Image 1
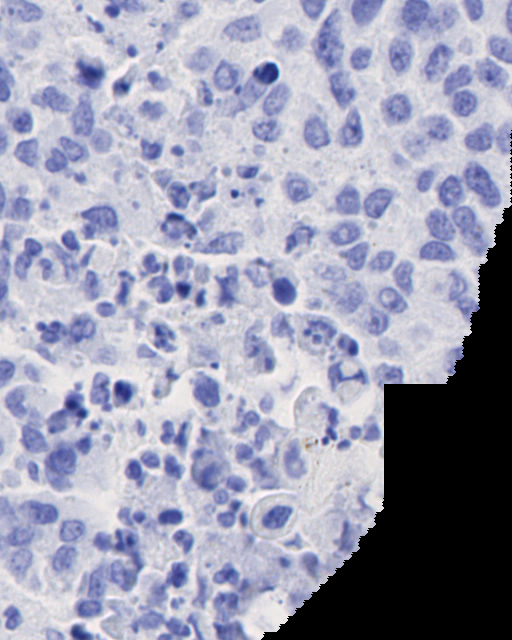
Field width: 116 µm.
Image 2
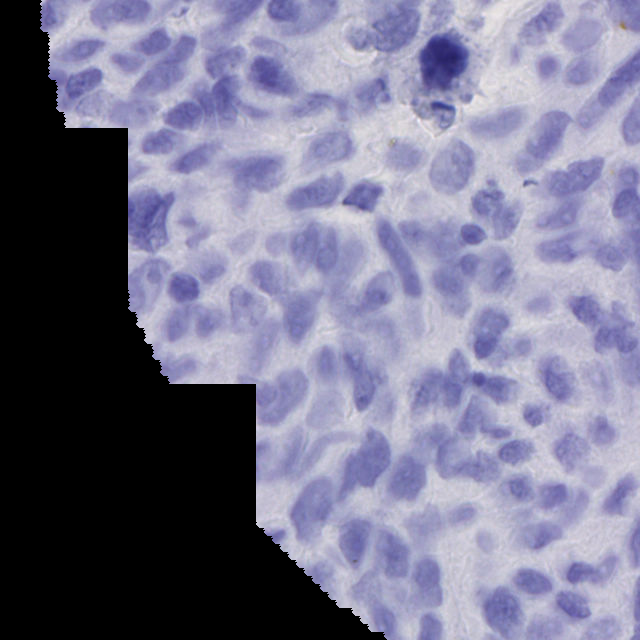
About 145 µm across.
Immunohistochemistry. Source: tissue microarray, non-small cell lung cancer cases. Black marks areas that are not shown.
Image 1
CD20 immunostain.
Tumor tissue.
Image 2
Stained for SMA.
The field consists mainly of tumor tissue.